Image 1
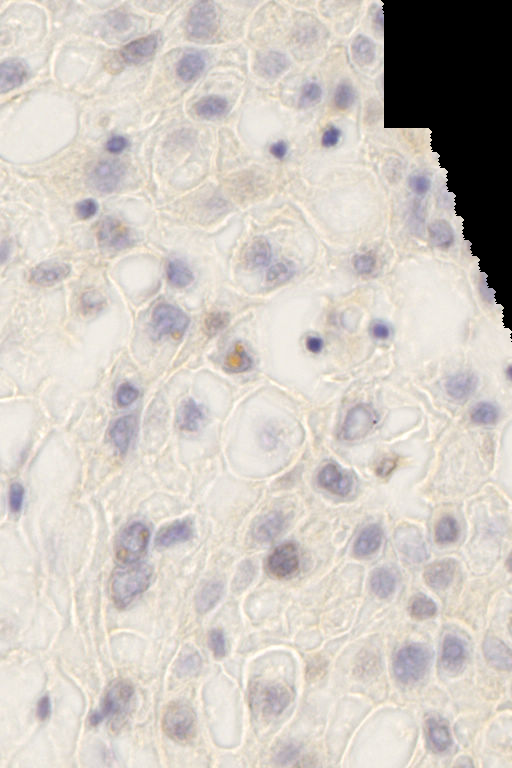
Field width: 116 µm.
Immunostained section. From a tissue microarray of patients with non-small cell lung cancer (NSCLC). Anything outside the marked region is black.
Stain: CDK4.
Tissue type: tumor.
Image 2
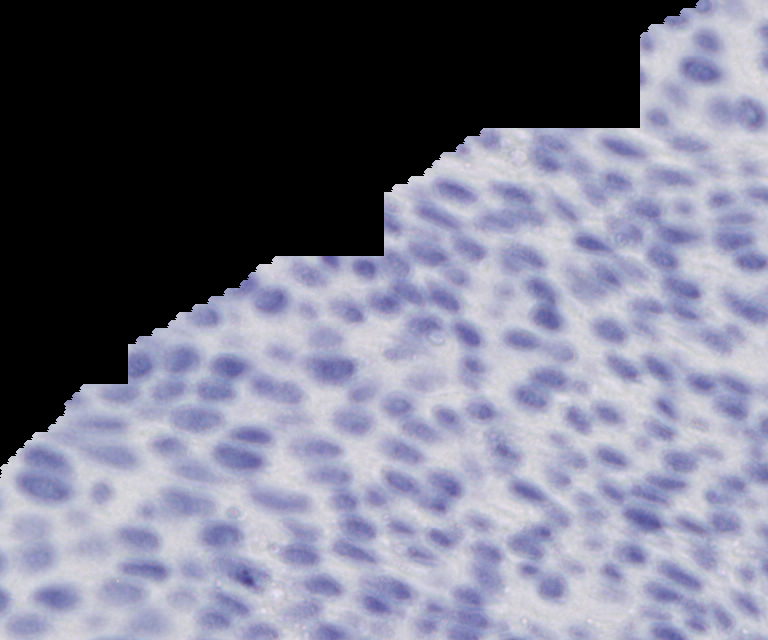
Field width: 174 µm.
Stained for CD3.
Tissue type: tumor.
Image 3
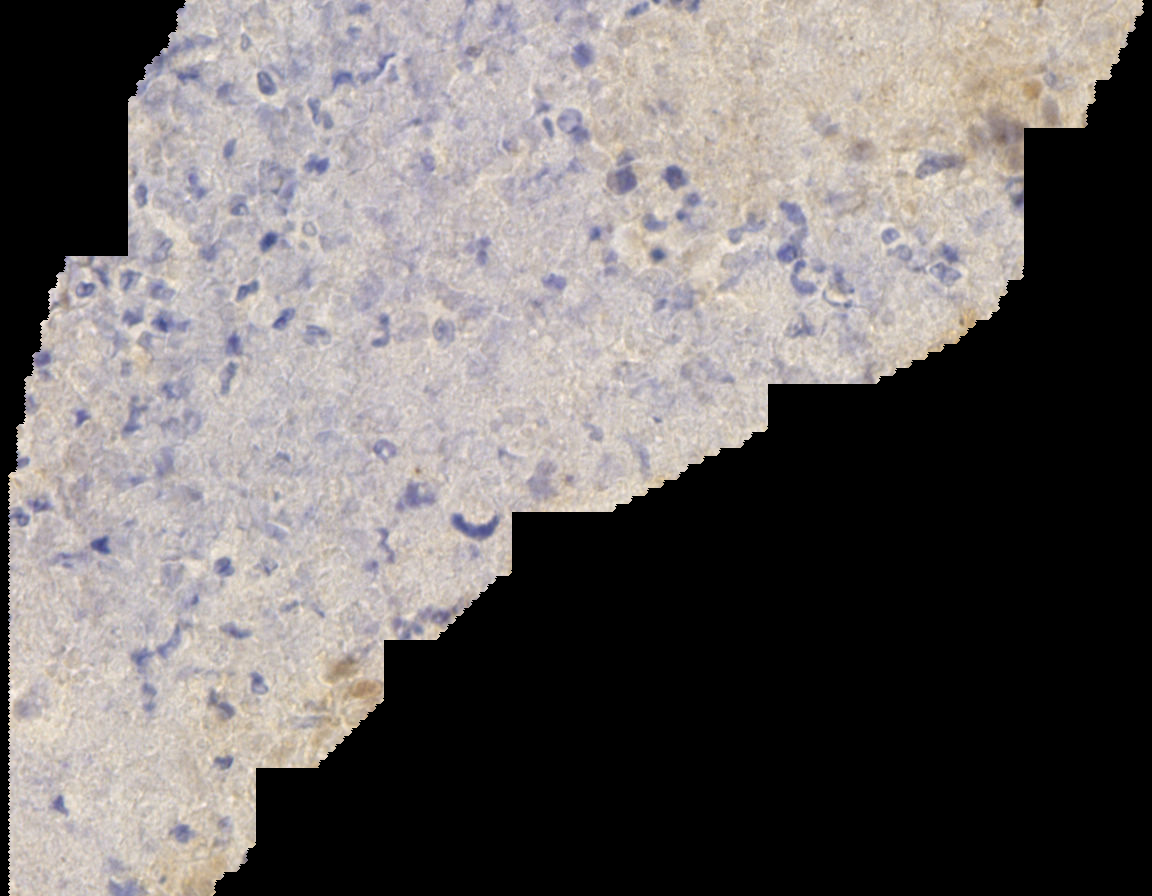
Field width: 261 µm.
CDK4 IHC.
Necrosis.
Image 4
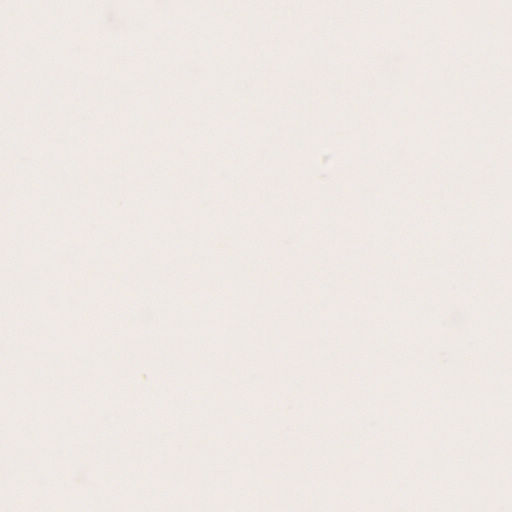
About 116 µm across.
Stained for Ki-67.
Tissue type: background.
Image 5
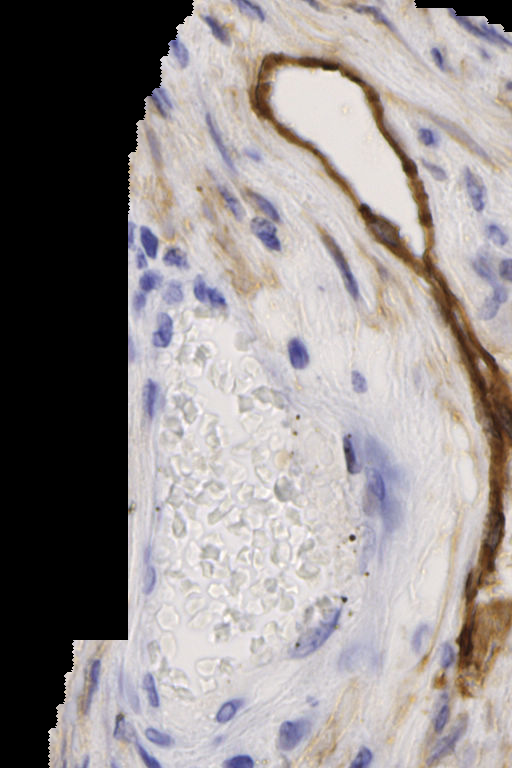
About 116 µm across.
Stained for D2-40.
Stroma.